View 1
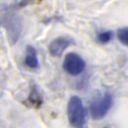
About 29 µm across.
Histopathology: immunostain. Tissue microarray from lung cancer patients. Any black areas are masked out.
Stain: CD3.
Alveoli.
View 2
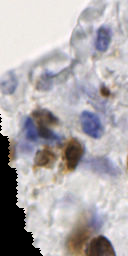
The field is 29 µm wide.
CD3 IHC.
Alveoli.
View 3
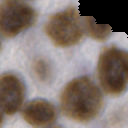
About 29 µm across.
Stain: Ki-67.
The region was marked as tumor tissue.